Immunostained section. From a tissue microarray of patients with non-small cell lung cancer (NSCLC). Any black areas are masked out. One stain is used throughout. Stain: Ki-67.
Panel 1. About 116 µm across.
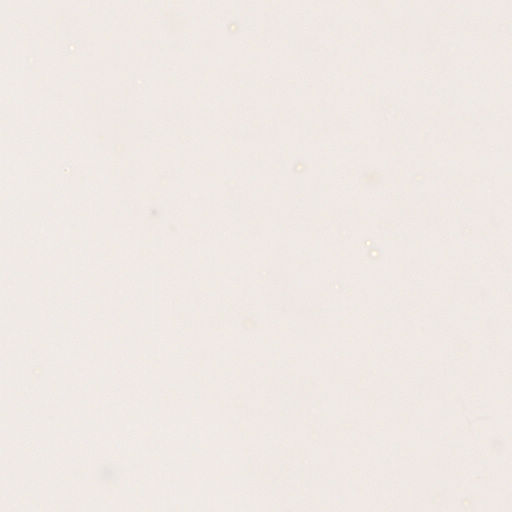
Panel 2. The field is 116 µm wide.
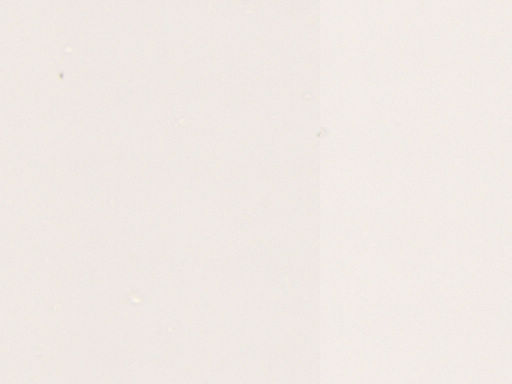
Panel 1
Tissue type: background.
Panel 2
Labeled "background".